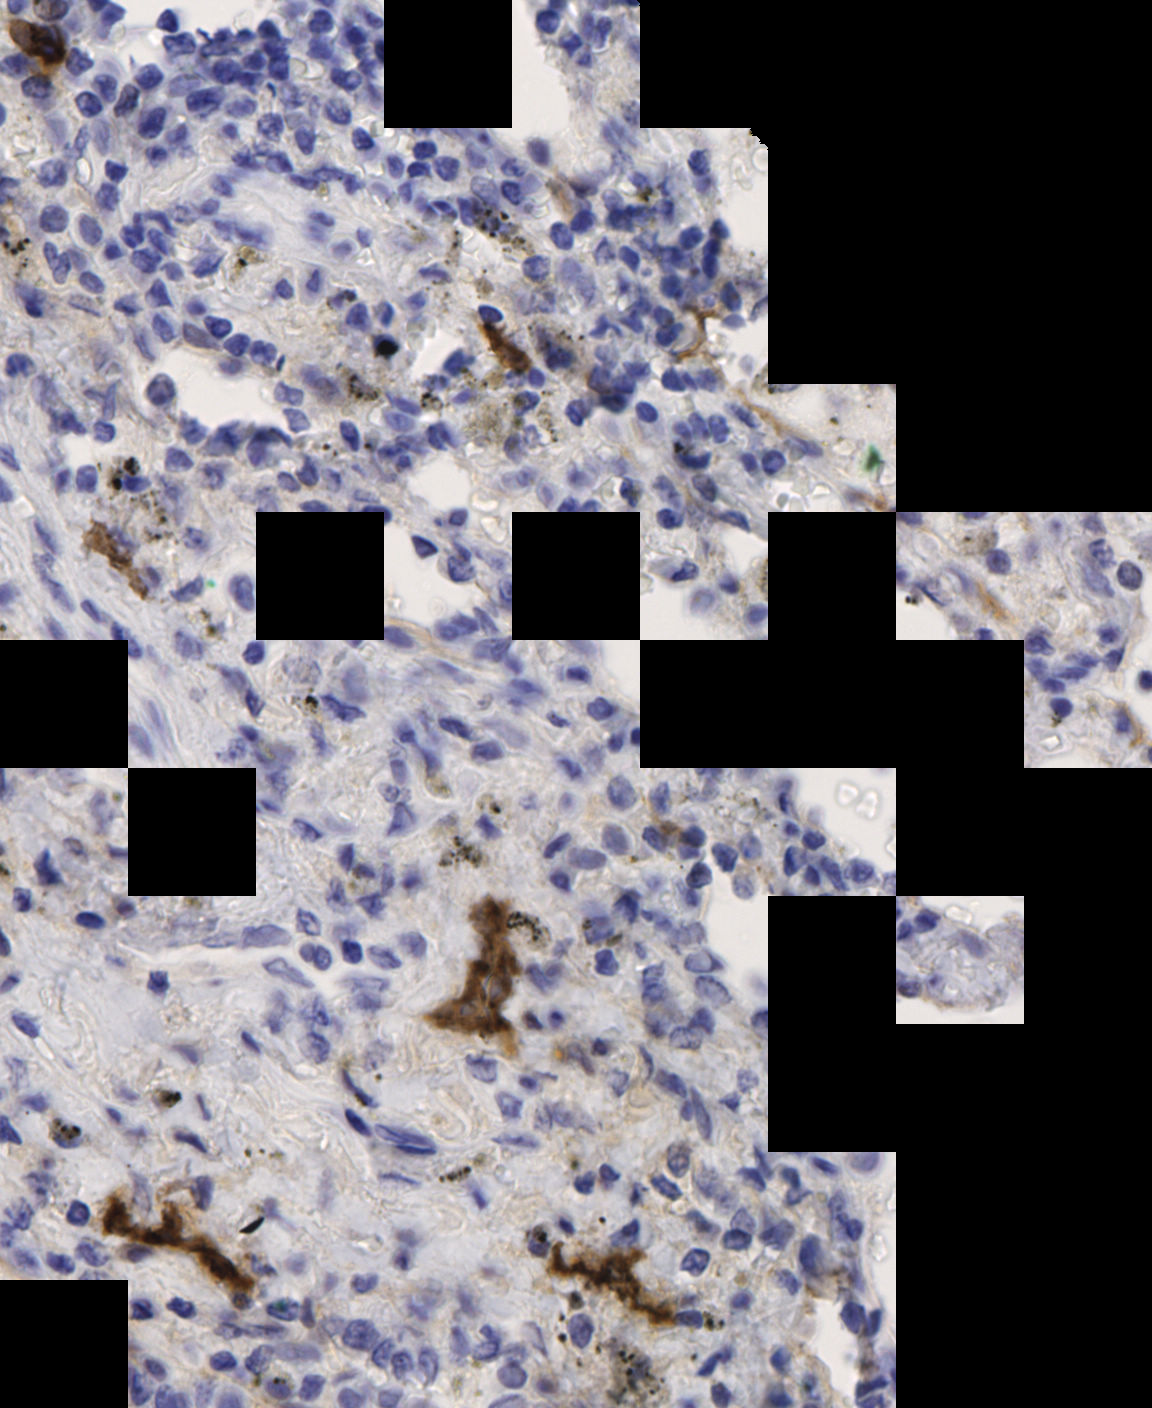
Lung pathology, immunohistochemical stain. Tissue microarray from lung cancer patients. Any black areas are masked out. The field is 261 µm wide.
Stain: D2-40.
Tissue type: alveolar tissue.